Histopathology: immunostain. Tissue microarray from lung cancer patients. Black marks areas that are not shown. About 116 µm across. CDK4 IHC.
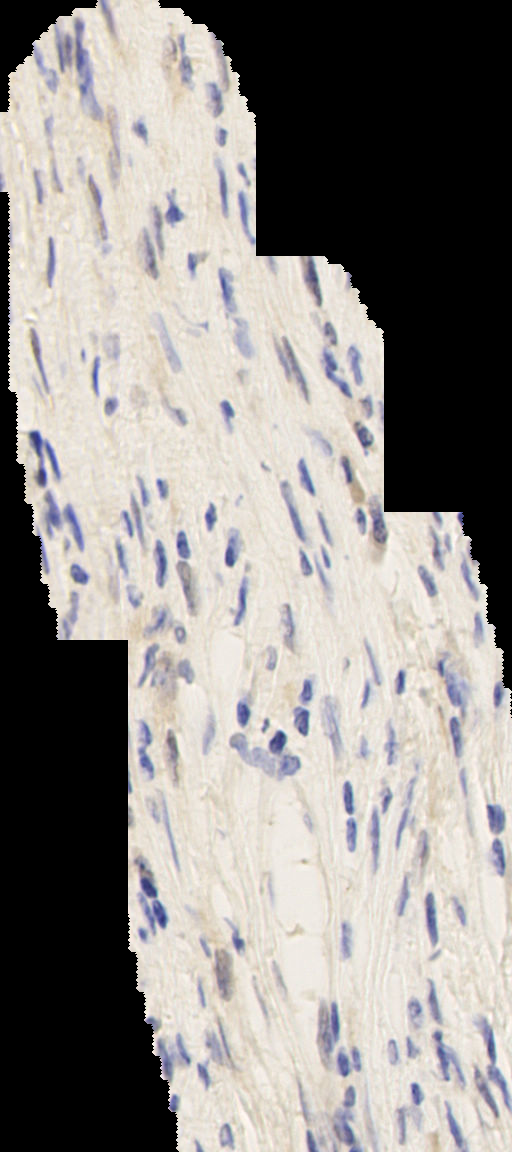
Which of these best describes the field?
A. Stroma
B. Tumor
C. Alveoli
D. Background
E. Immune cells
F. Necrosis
A. Stroma